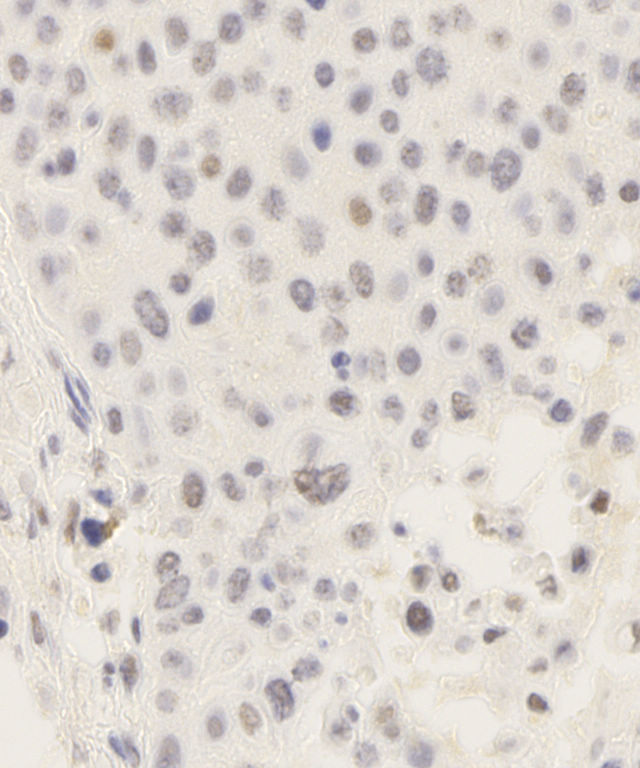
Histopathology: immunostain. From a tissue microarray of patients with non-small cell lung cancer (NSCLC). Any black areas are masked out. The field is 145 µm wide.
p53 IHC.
Predominantly tumor.